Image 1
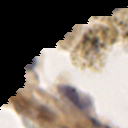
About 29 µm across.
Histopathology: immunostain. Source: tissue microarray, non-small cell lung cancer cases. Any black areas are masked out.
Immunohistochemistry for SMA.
This field shows alveoli.
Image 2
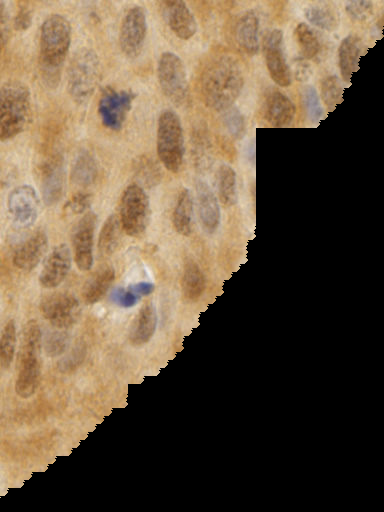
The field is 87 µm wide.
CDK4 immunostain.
Predominantly tumor.
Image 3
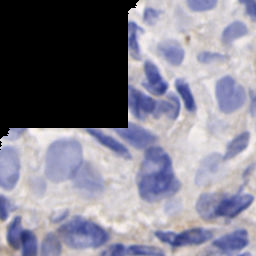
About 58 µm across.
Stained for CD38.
Tissue type: tumor.
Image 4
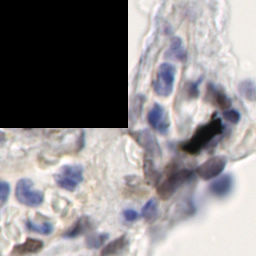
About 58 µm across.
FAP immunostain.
Alveoli.